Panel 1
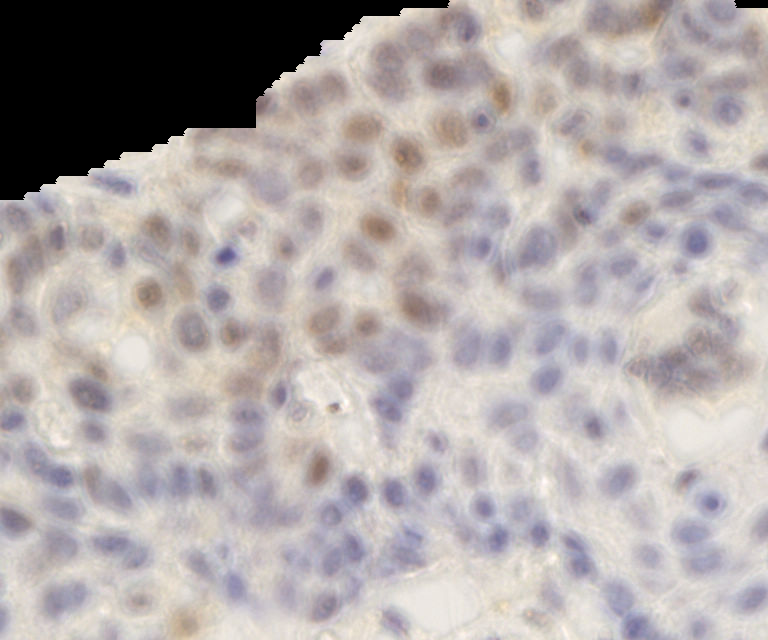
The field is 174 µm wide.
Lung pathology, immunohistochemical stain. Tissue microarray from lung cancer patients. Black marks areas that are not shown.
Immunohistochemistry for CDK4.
Tumor tissue.
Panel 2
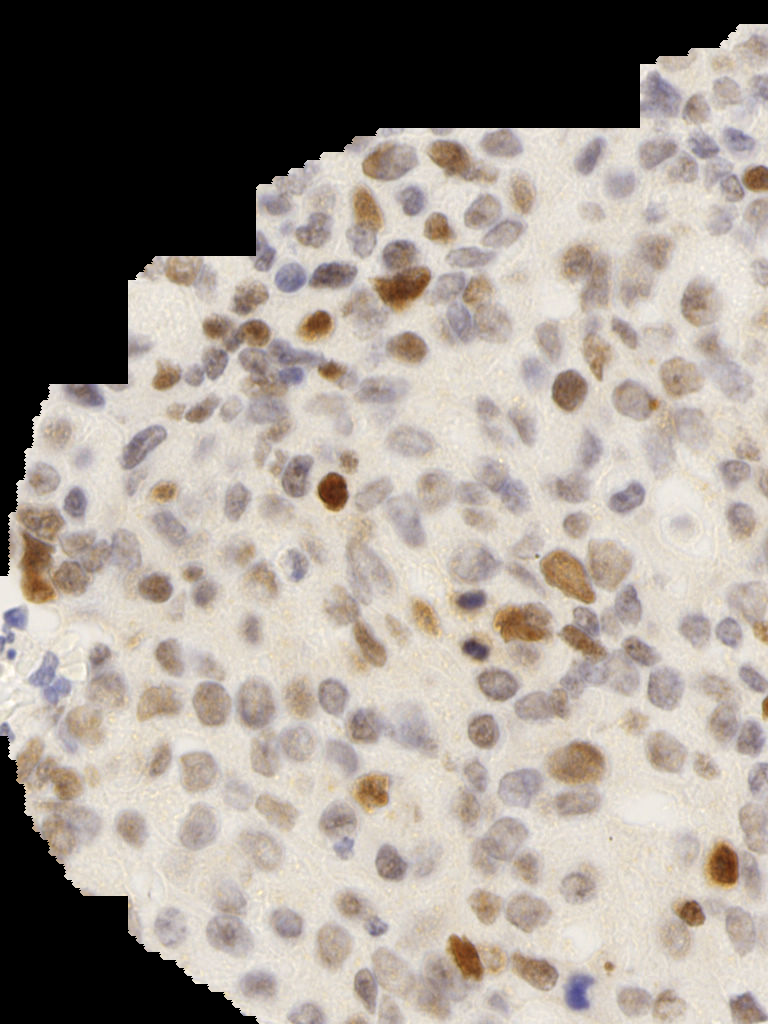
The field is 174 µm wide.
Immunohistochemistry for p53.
Tumor tissue.